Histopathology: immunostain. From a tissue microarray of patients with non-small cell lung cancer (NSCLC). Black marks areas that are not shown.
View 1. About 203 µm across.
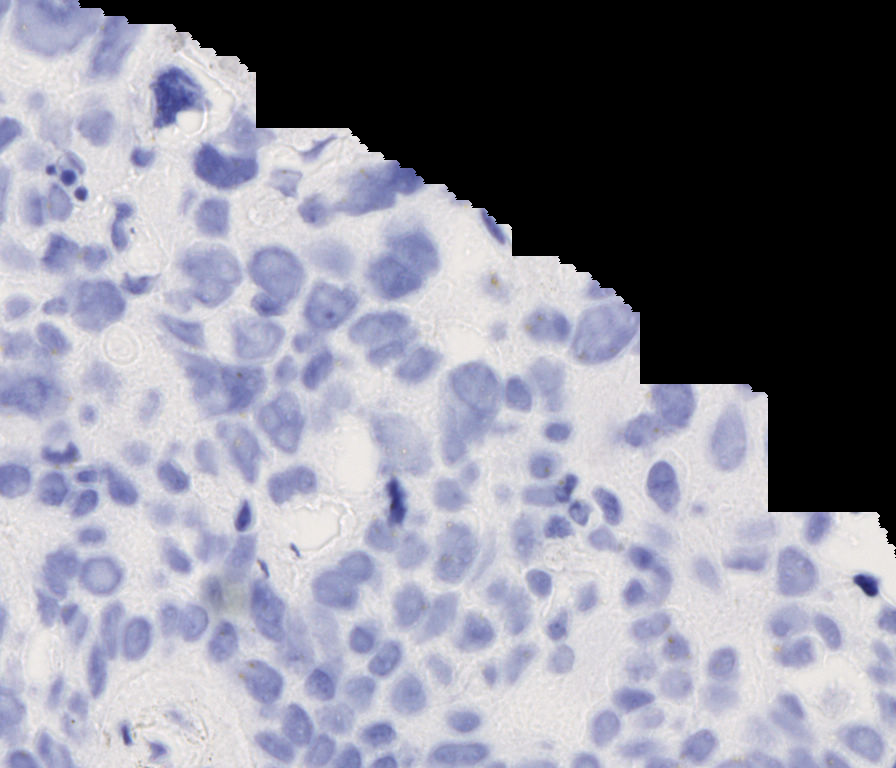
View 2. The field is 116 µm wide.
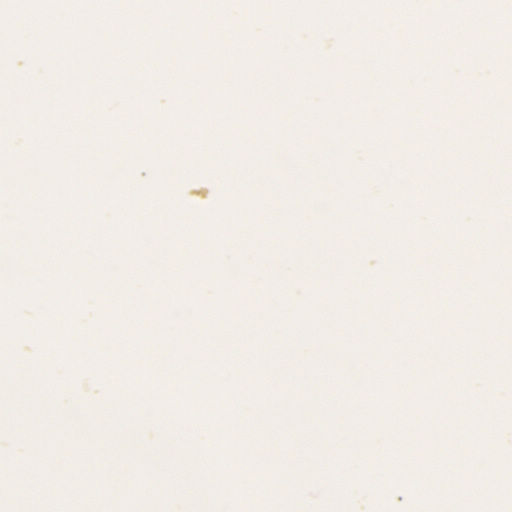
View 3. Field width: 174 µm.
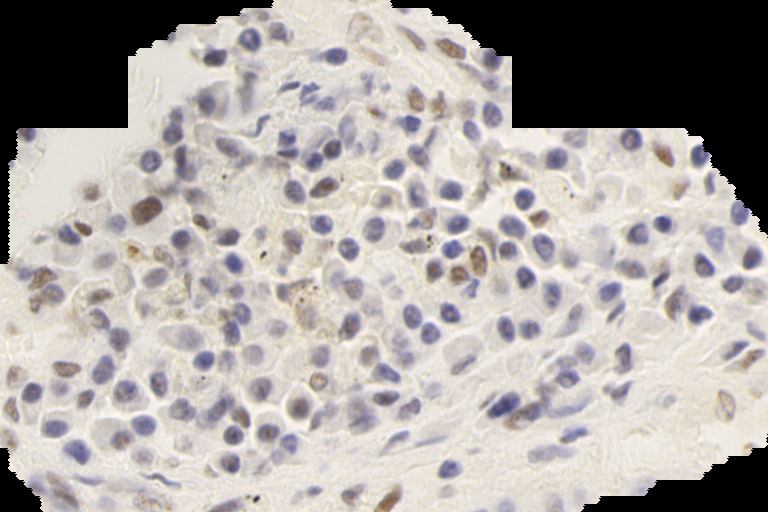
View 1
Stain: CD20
Tissue: tumor
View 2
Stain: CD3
Tissue: background
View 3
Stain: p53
Tissue: stroma